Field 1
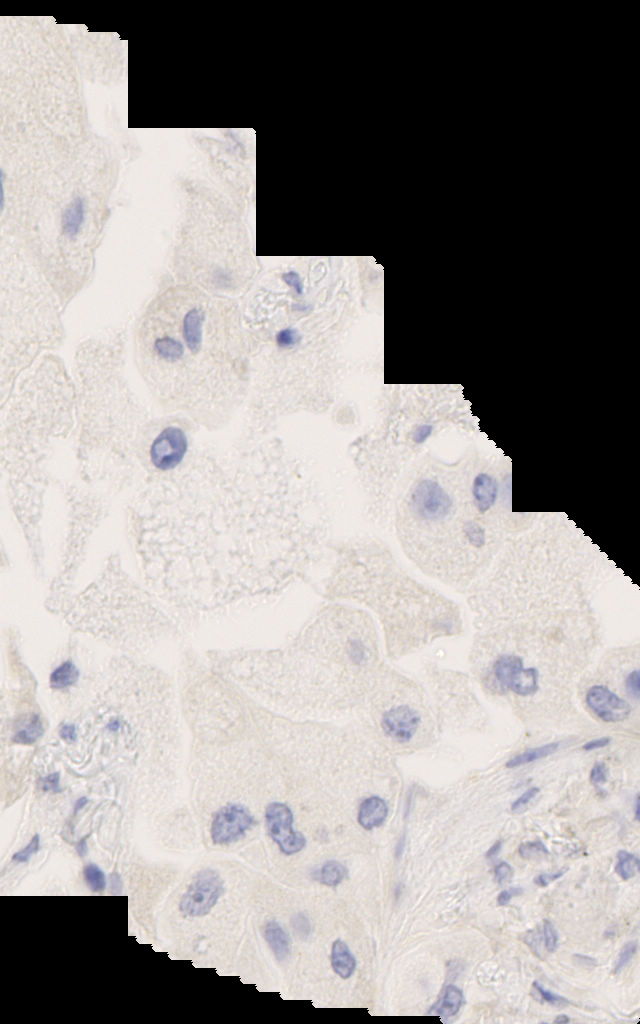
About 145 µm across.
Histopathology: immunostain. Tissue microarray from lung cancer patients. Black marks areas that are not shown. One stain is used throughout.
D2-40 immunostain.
Tissue type: tumor tissue.
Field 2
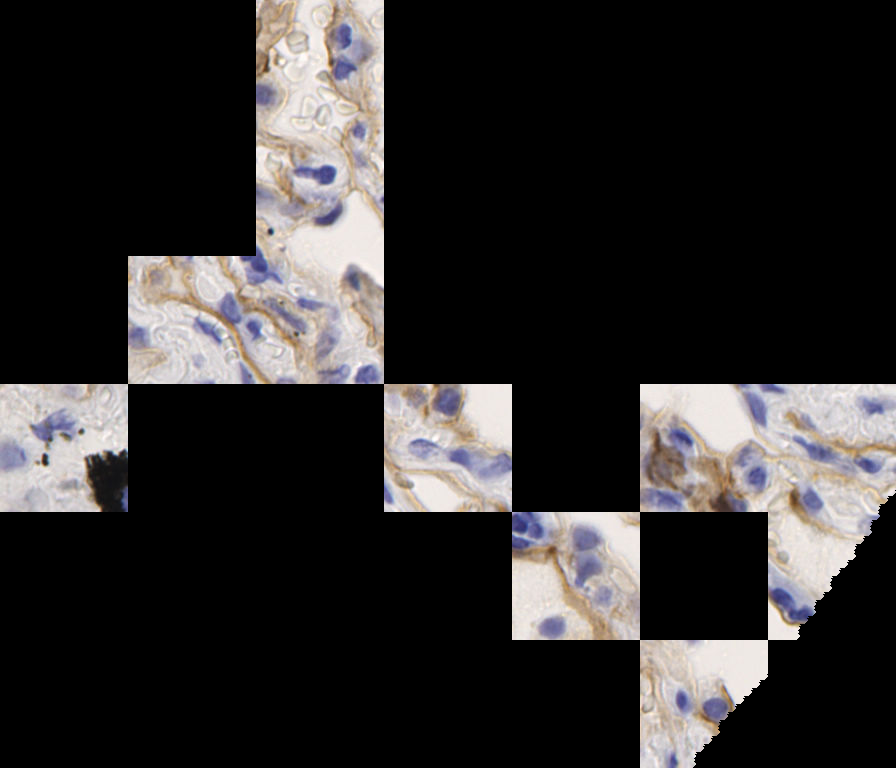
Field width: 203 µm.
The region was marked as alveoli.
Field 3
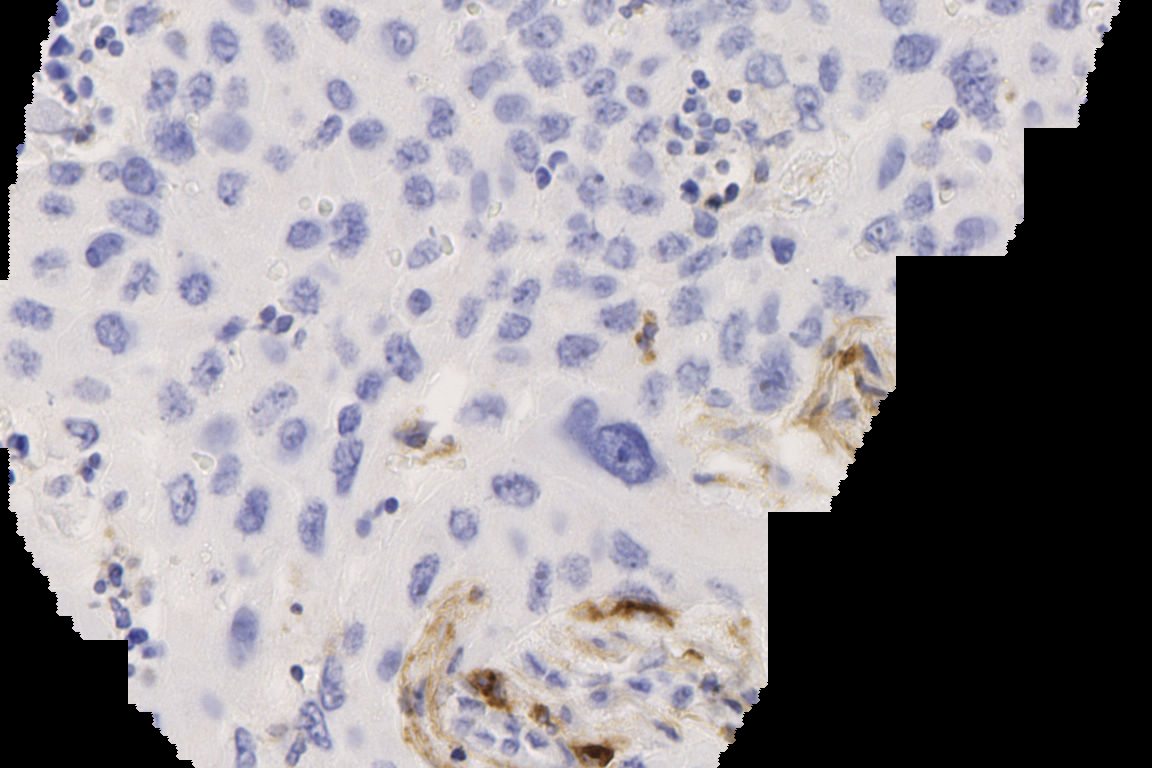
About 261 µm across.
The region was marked as tumor tissue.
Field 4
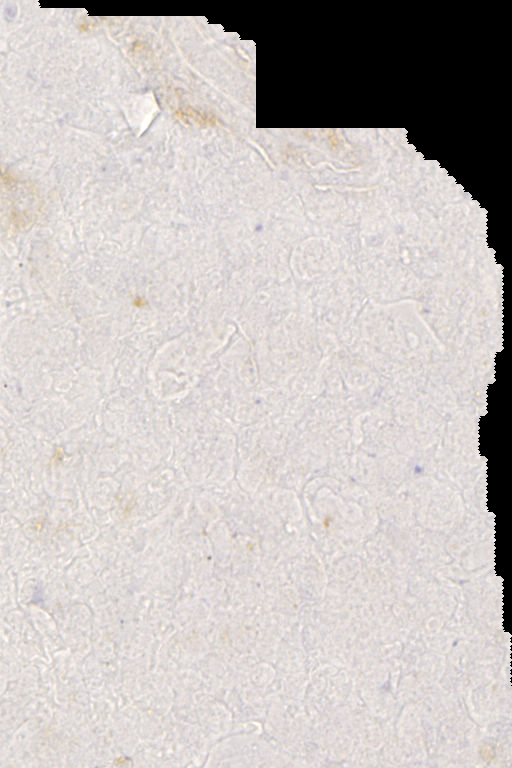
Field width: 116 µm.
The region was marked as necrotic tissue.